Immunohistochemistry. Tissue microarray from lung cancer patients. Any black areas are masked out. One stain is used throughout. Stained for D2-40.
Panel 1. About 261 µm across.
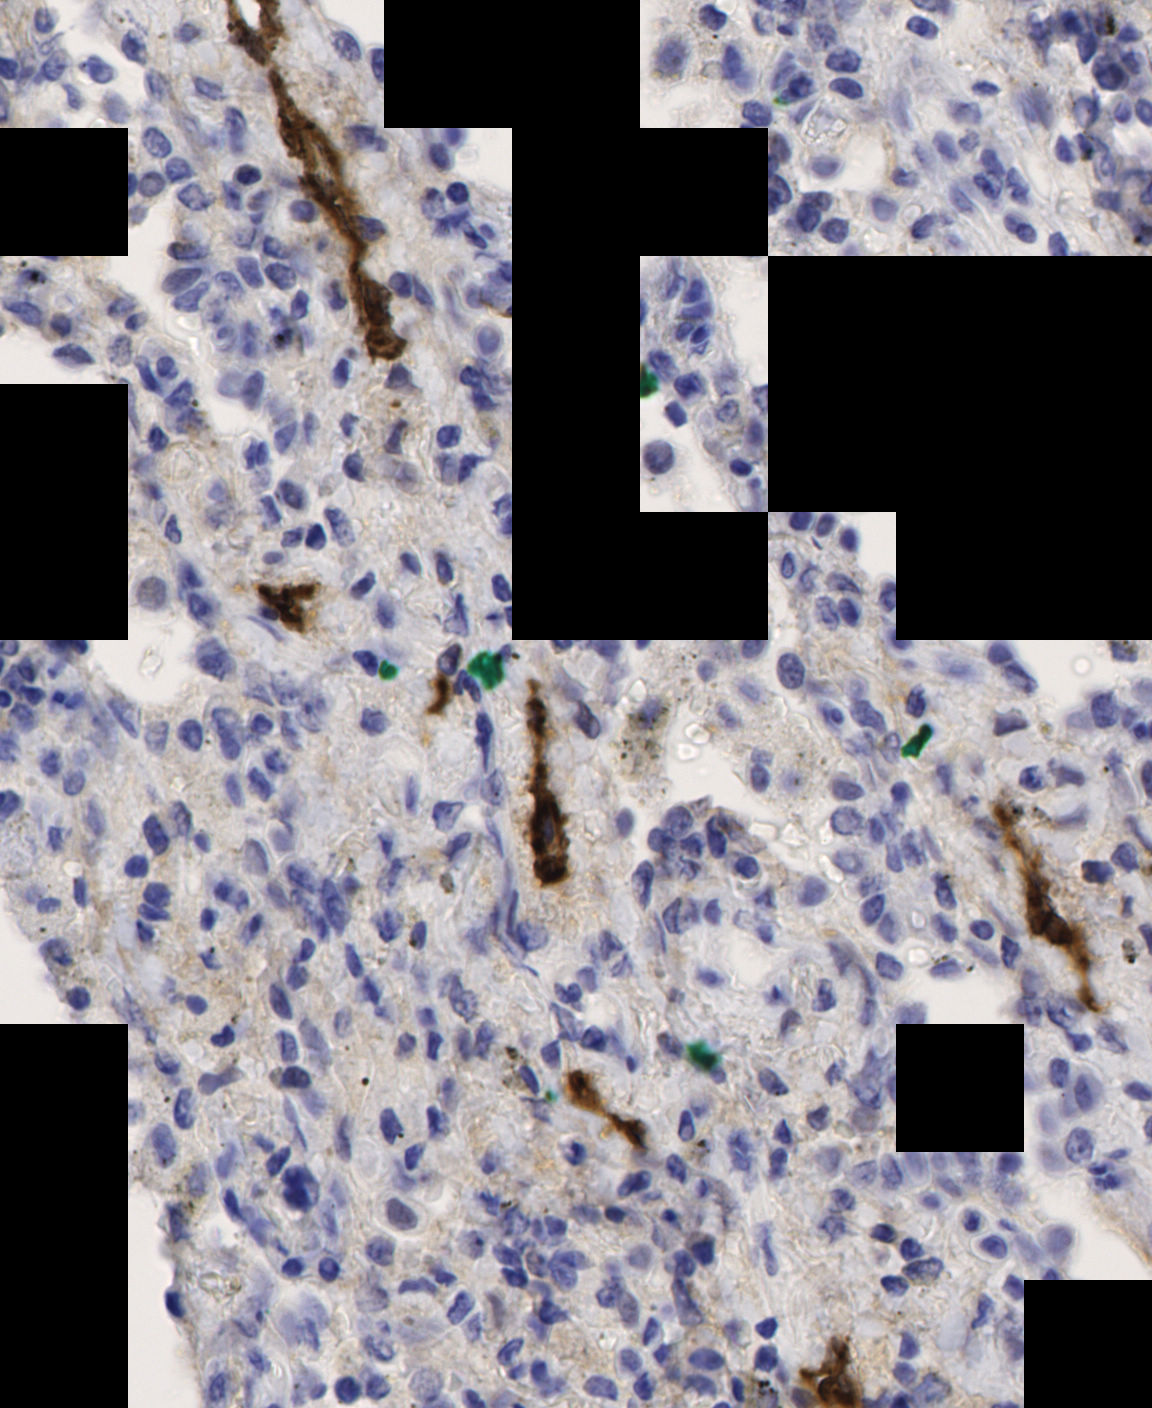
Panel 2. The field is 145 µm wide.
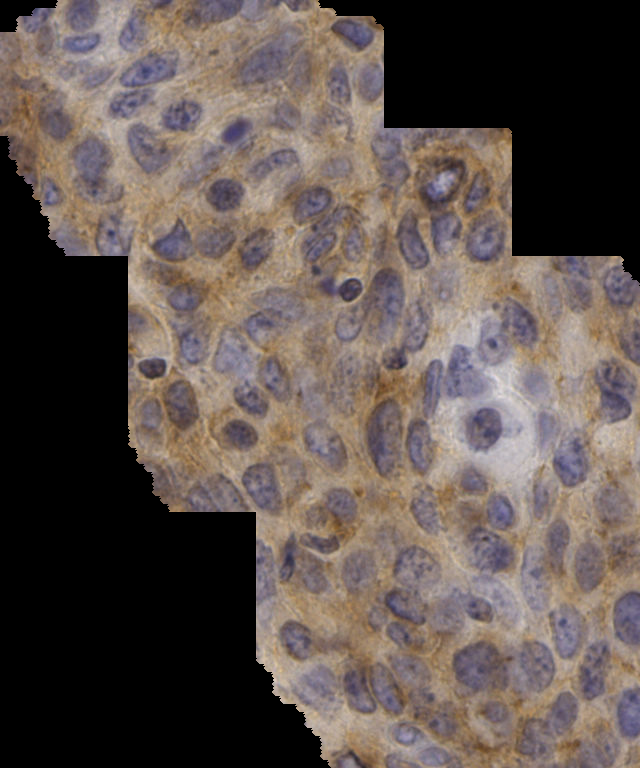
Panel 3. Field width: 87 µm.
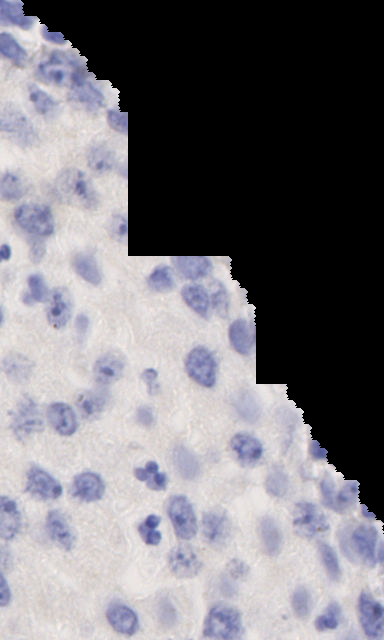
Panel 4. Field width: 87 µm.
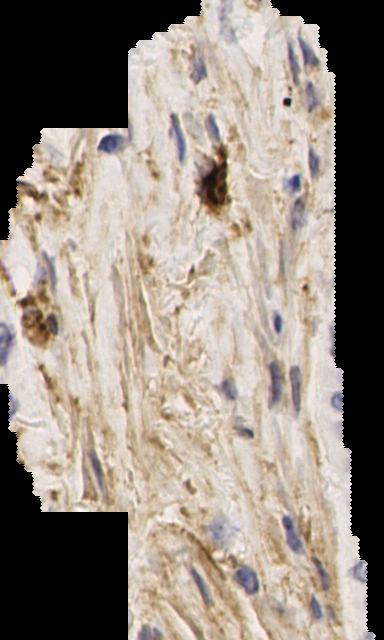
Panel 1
This field shows alveolar tissue.
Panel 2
The field consists mainly of tumor cells.
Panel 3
The region was marked as tumor cells.
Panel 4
Stroma.